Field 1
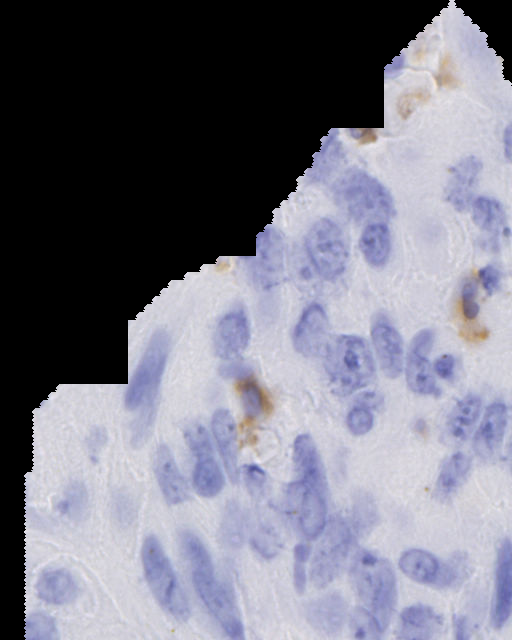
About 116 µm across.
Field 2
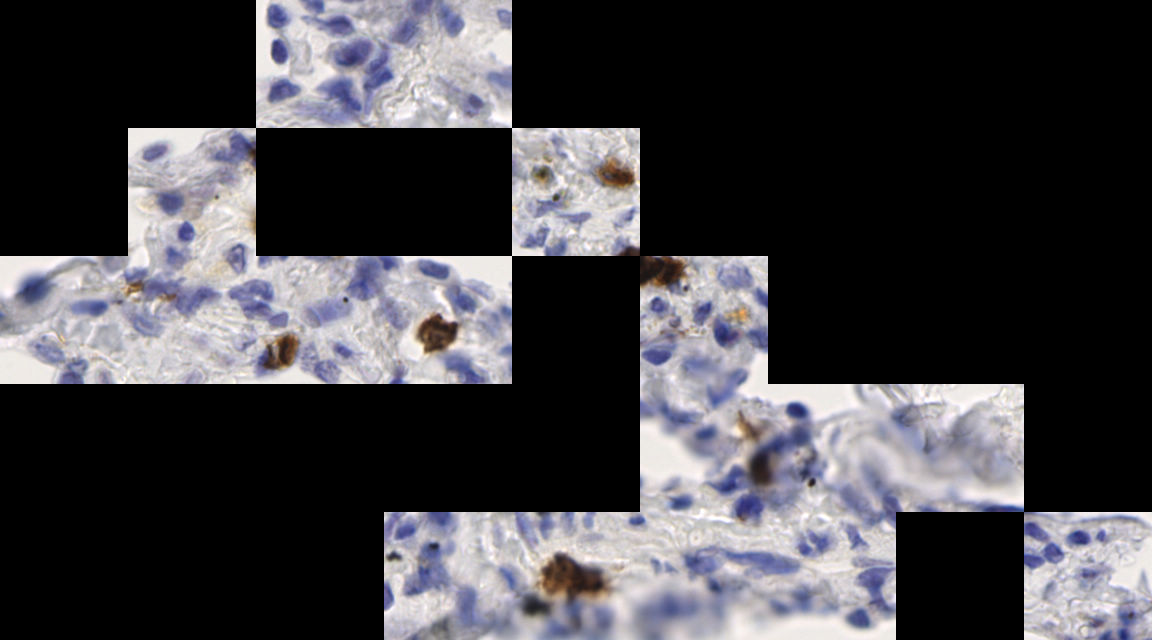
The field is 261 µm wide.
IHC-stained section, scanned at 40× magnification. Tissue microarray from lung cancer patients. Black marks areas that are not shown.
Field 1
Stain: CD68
Tissue: tumor
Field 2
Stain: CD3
Tissue: alveoli